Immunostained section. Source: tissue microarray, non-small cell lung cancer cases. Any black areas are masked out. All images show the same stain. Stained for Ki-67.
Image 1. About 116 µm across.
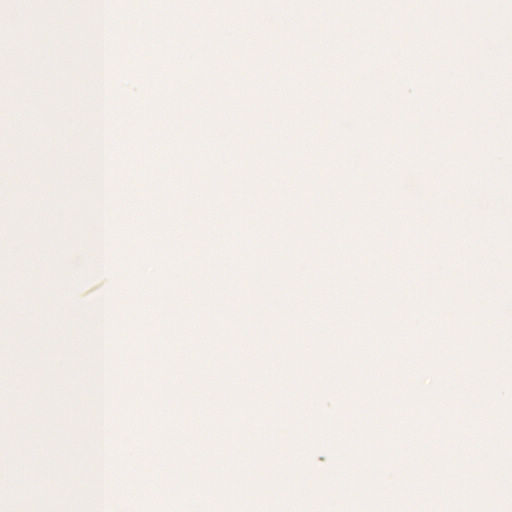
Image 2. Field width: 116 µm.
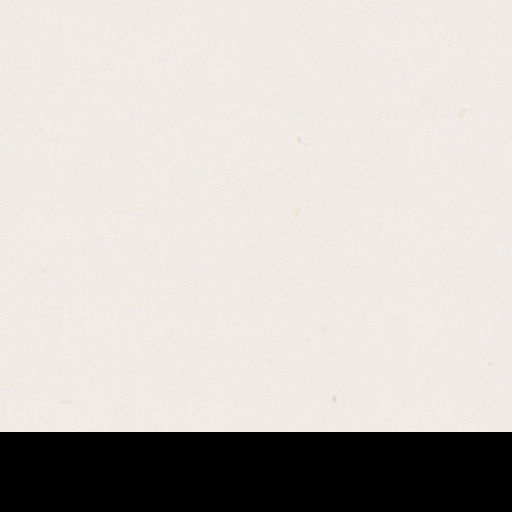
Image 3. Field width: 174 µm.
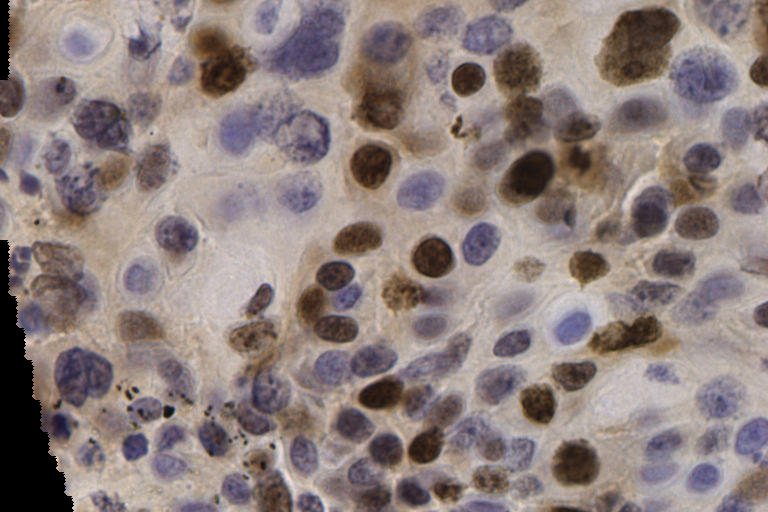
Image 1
Tissue: background
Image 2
Tissue: background
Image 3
Tissue: tumor